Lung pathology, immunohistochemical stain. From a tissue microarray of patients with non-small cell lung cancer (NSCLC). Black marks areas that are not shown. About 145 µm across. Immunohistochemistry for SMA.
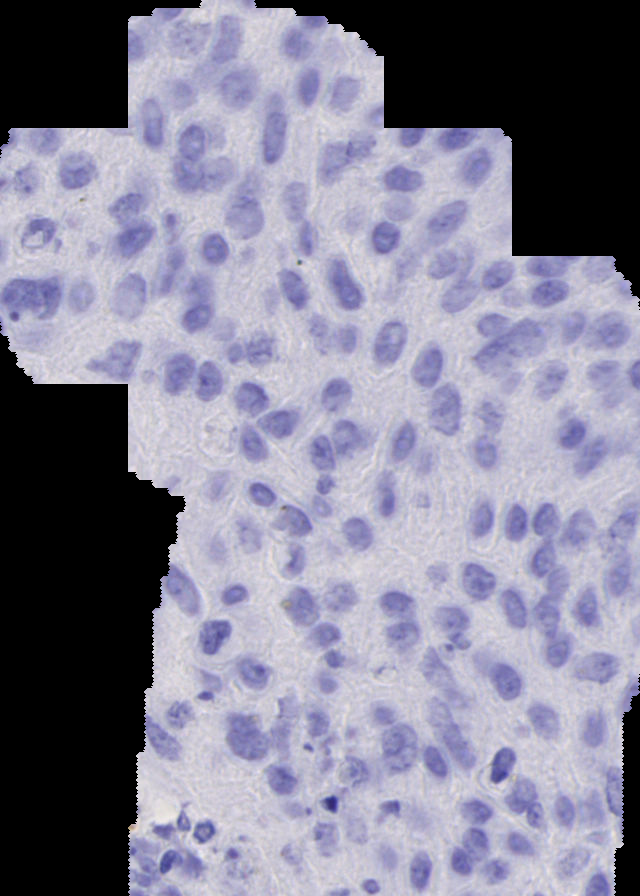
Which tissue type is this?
Tumor tissue.